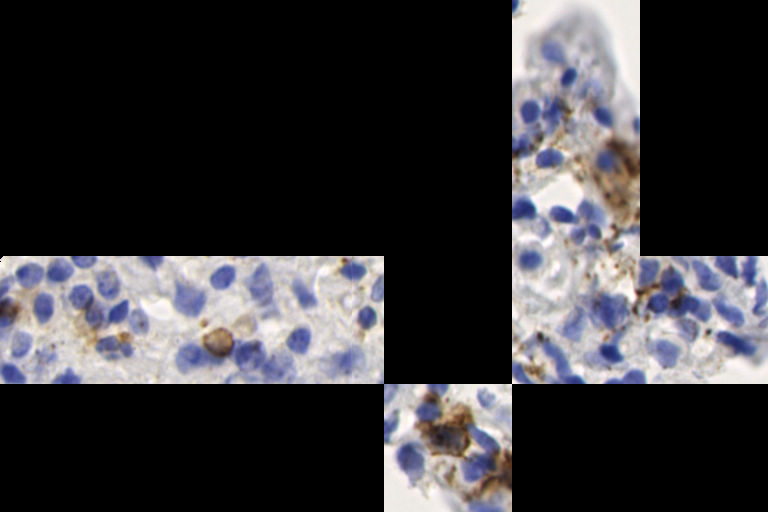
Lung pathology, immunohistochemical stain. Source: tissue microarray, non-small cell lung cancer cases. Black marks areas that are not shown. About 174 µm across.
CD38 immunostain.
Tissue type: alveoli.